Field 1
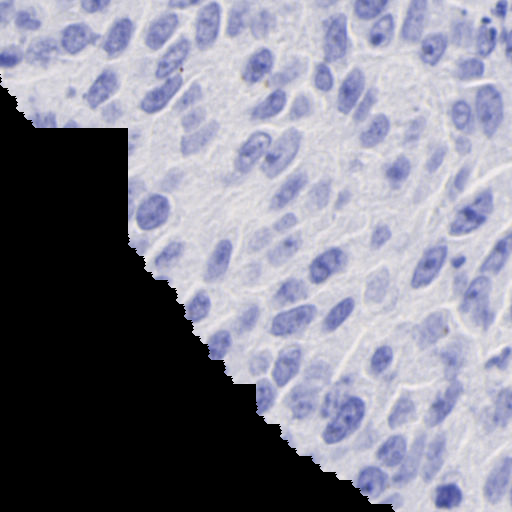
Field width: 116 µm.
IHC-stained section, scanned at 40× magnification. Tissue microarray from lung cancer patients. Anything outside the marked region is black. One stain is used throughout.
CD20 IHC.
Tissue type: tumor tissue.
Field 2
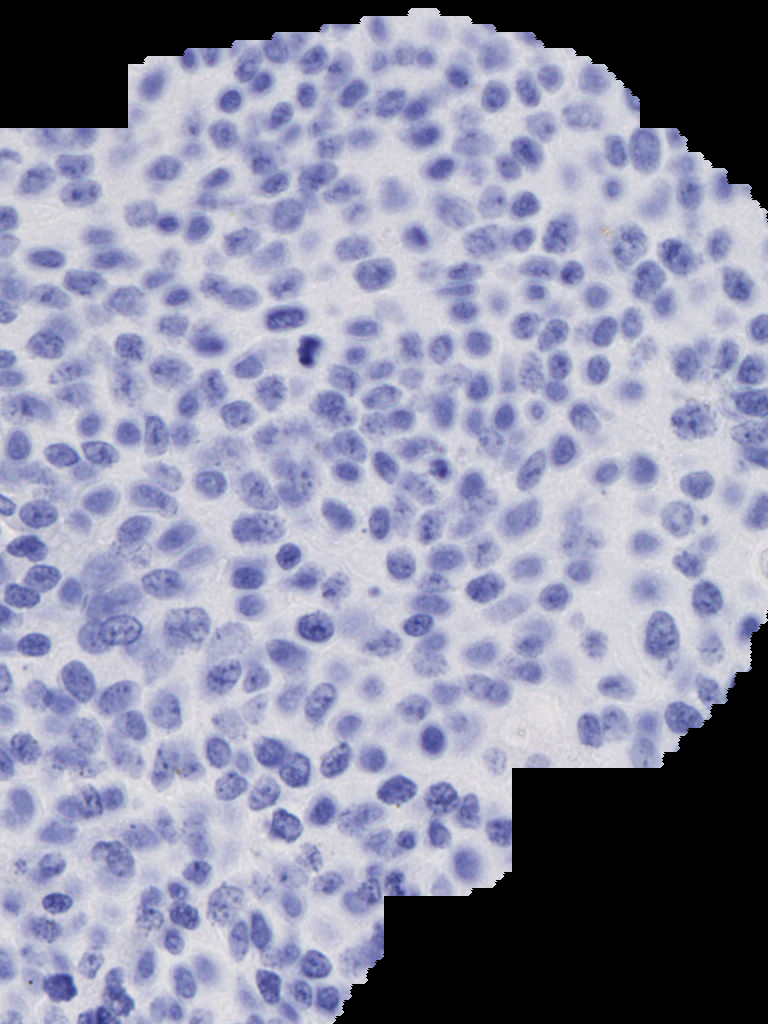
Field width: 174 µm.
The field consists mainly of tumor tissue.
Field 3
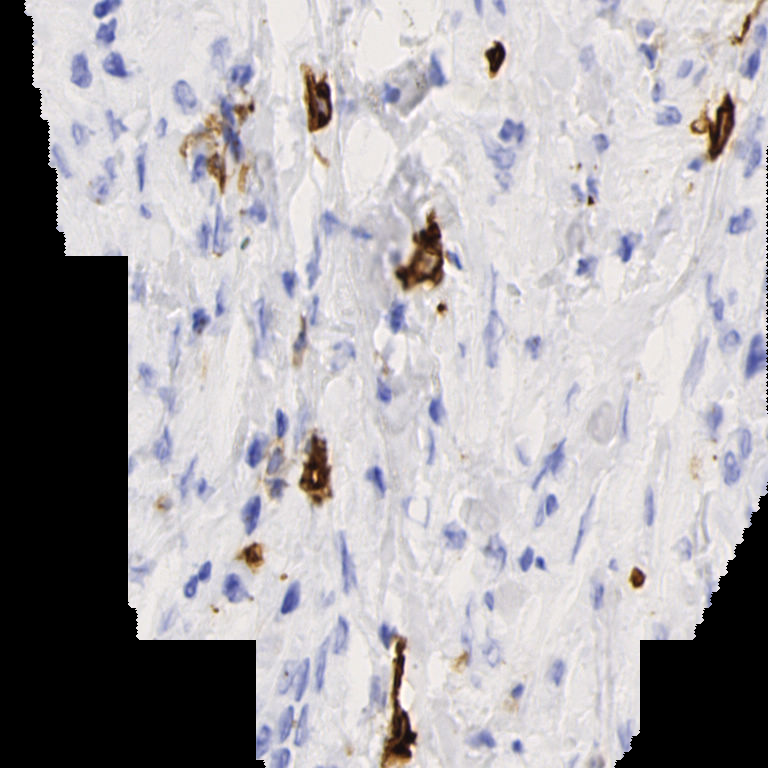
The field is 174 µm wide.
The region was marked as stromal tissue.
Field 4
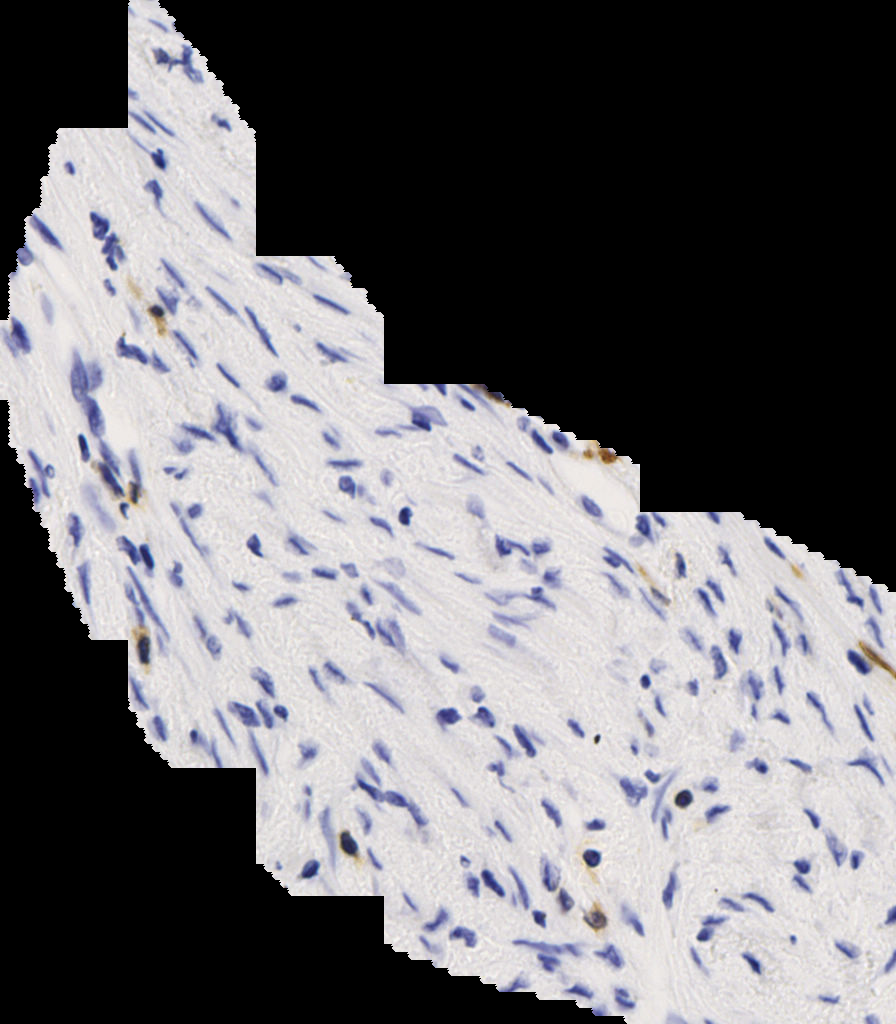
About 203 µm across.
This field shows stromal tissue.